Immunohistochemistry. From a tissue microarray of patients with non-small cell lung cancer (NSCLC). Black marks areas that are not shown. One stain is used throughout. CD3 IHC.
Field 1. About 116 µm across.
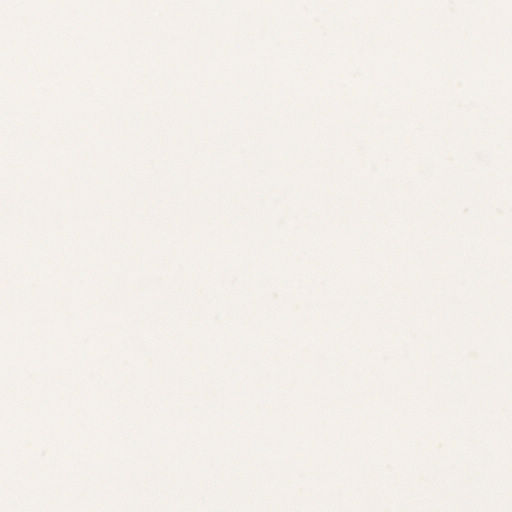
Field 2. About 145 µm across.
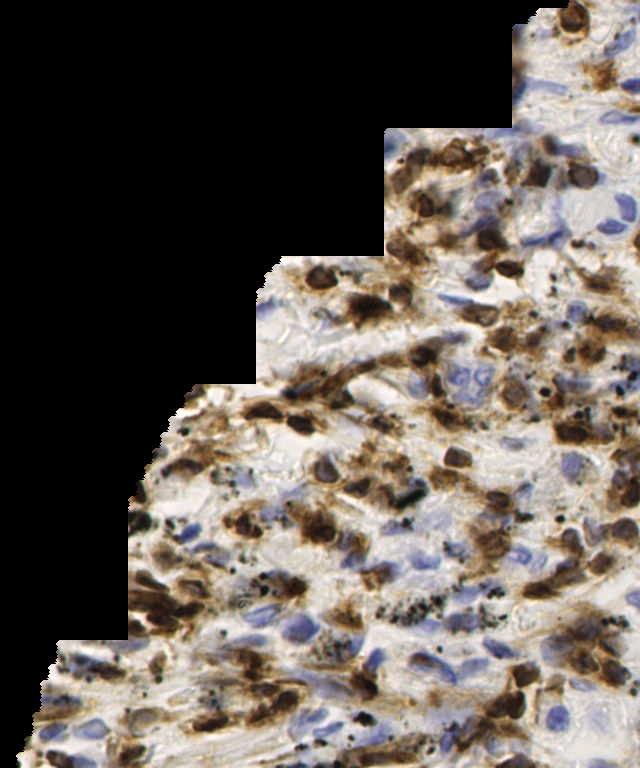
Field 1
Background.
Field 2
Immune cells.